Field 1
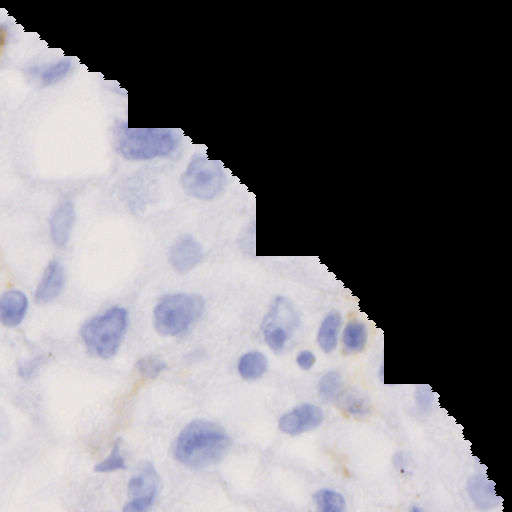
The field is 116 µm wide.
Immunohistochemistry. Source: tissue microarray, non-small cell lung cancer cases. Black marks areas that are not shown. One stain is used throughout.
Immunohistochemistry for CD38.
The region was marked as tumor cells.
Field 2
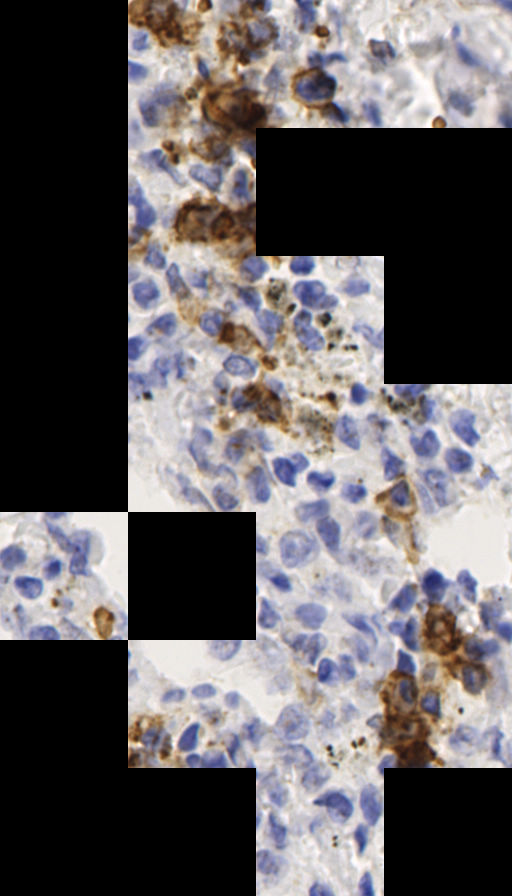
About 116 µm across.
Tissue type: alveolar tissue.
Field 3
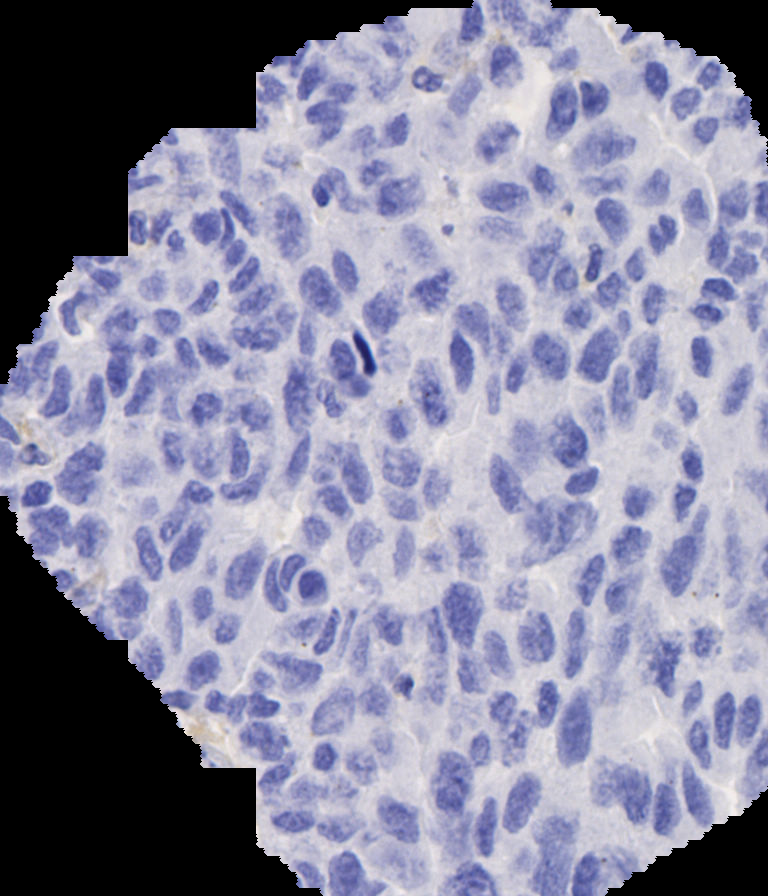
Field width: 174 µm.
This field shows tumor cells.